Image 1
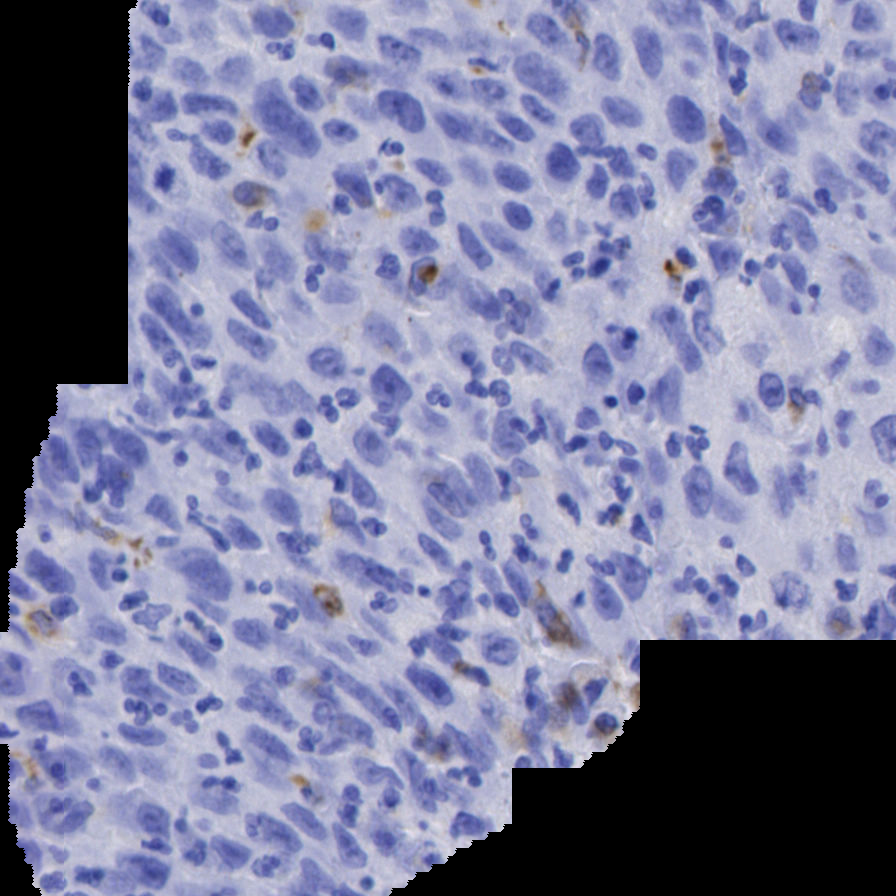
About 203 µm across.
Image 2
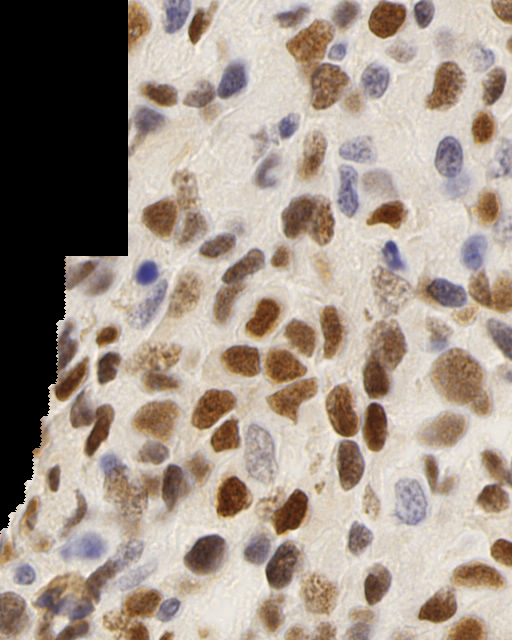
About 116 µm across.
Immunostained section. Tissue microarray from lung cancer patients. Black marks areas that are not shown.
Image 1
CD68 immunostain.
Tissue type: tumor tissue.
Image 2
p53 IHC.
This field shows tumor tissue.